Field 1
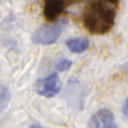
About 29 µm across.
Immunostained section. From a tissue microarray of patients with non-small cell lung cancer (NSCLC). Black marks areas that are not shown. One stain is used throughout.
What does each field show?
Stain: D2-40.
Alveolar tissue.
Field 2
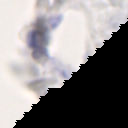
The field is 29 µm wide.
Alveolar tissue.
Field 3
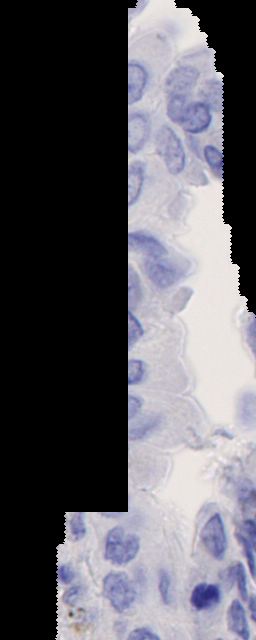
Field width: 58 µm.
Tumor.